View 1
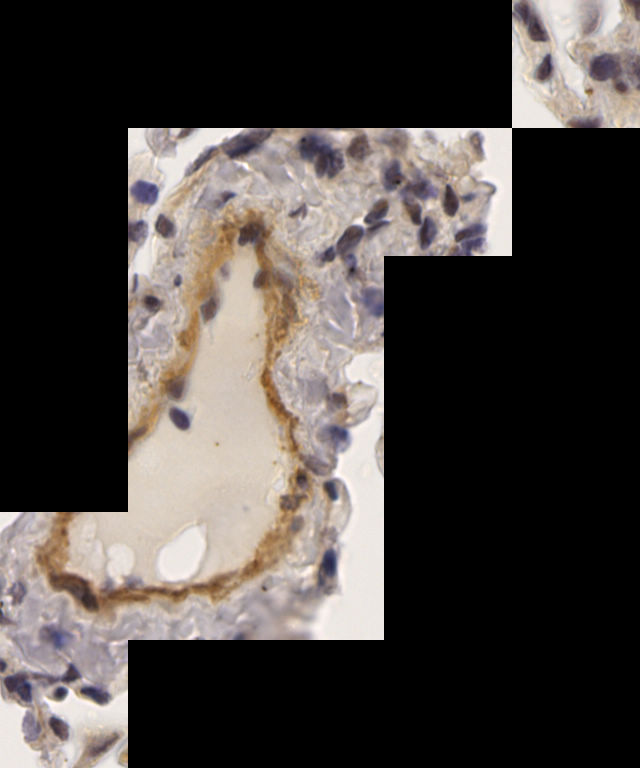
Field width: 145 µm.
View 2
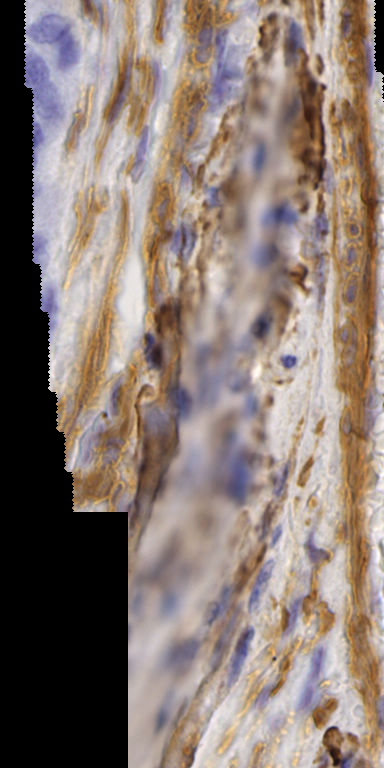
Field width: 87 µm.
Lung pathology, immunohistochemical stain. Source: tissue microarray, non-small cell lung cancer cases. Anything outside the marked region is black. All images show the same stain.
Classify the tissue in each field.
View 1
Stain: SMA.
Alveolar tissue.
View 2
Stromal tissue.